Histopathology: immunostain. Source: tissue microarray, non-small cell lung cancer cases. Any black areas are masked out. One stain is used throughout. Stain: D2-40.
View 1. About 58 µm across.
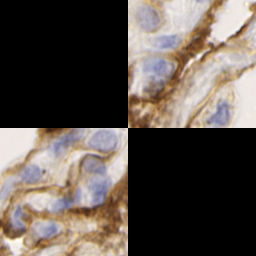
The region was marked as alveolar tissue.
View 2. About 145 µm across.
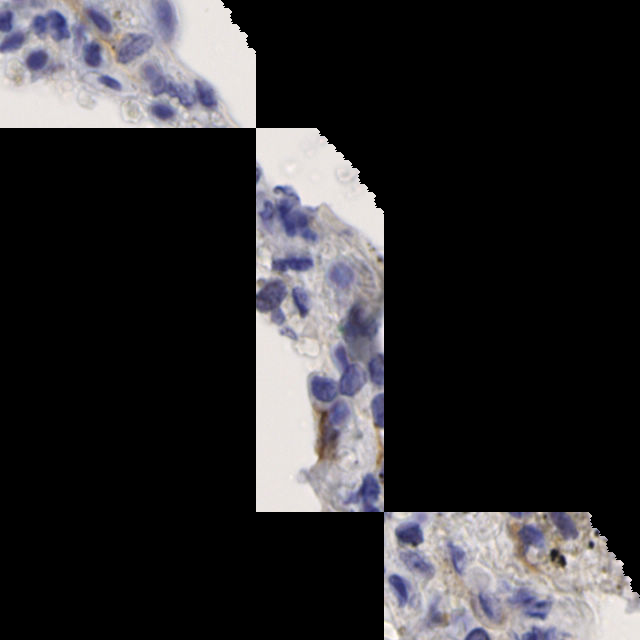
This field shows alveolar tissue.
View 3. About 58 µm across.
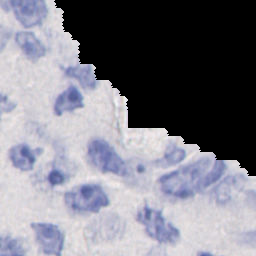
Tissue type: tumor cells.
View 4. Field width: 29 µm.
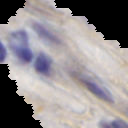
Stromal tissue.